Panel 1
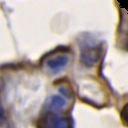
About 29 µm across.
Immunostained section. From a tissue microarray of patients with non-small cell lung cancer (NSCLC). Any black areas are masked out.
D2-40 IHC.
The region was marked as alveolar tissue.
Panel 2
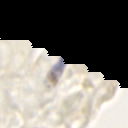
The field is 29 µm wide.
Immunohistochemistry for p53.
The field consists mainly of alveolar tissue.
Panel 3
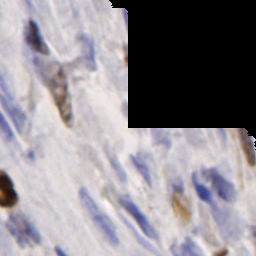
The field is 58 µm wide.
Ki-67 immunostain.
Stroma.
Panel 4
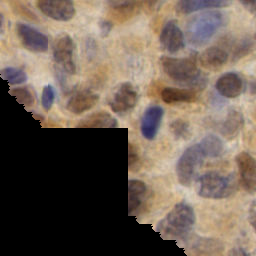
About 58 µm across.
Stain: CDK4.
Predominantly tumor tissue.